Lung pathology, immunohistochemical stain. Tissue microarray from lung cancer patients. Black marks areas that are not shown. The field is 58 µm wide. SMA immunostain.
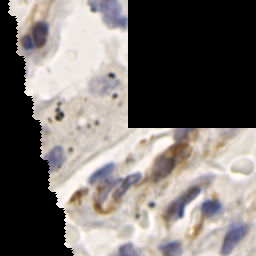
Predominantly alveoli.